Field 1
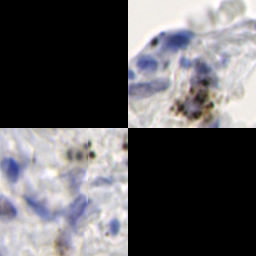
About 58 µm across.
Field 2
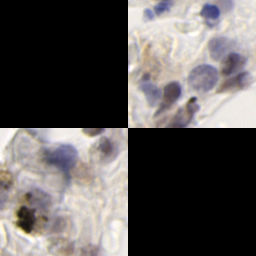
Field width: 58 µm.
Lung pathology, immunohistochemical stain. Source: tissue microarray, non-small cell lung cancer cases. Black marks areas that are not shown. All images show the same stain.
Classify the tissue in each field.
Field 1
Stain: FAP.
Alveoli.
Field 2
Alveoli.